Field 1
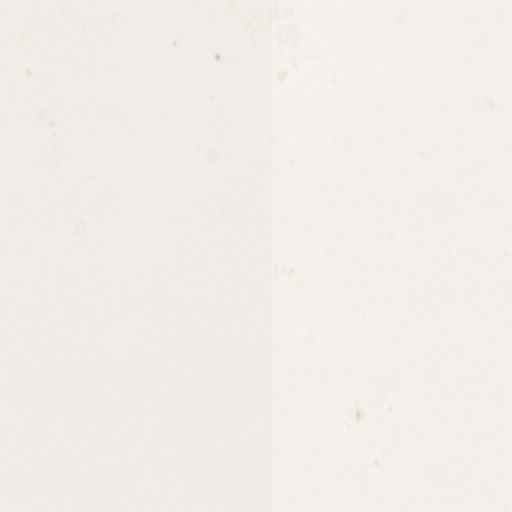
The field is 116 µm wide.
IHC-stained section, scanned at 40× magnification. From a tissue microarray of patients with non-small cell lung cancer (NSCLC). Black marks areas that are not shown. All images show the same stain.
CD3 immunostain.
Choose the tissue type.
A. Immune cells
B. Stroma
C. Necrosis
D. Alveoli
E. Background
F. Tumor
E. Background
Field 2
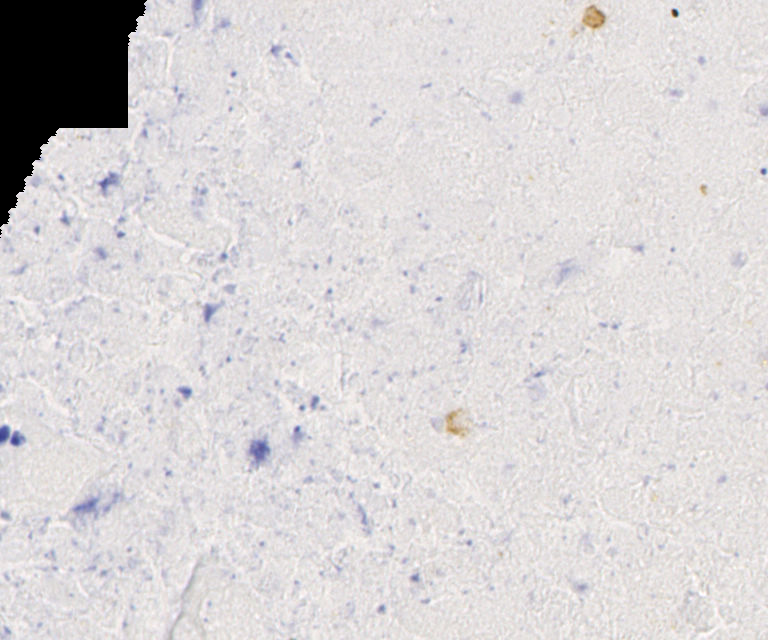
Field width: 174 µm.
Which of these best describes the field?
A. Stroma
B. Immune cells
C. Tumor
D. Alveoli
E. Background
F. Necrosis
F. Necrosis